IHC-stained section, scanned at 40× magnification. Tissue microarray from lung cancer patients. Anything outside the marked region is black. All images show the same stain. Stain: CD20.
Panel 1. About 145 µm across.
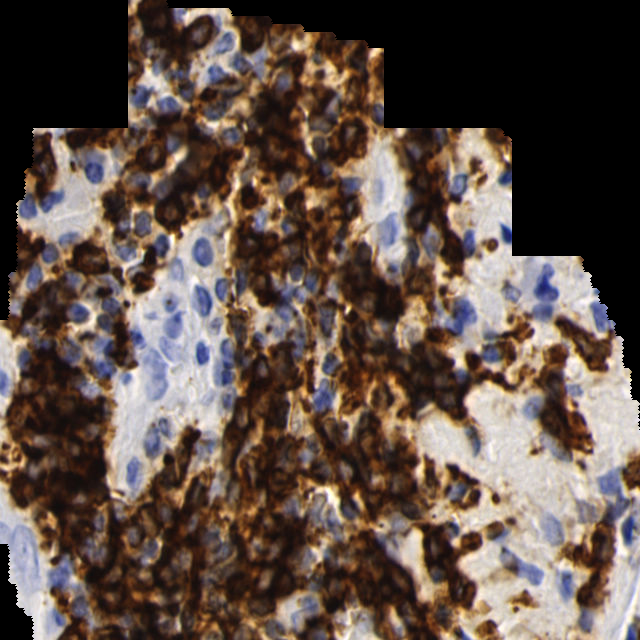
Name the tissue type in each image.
Immune cells.
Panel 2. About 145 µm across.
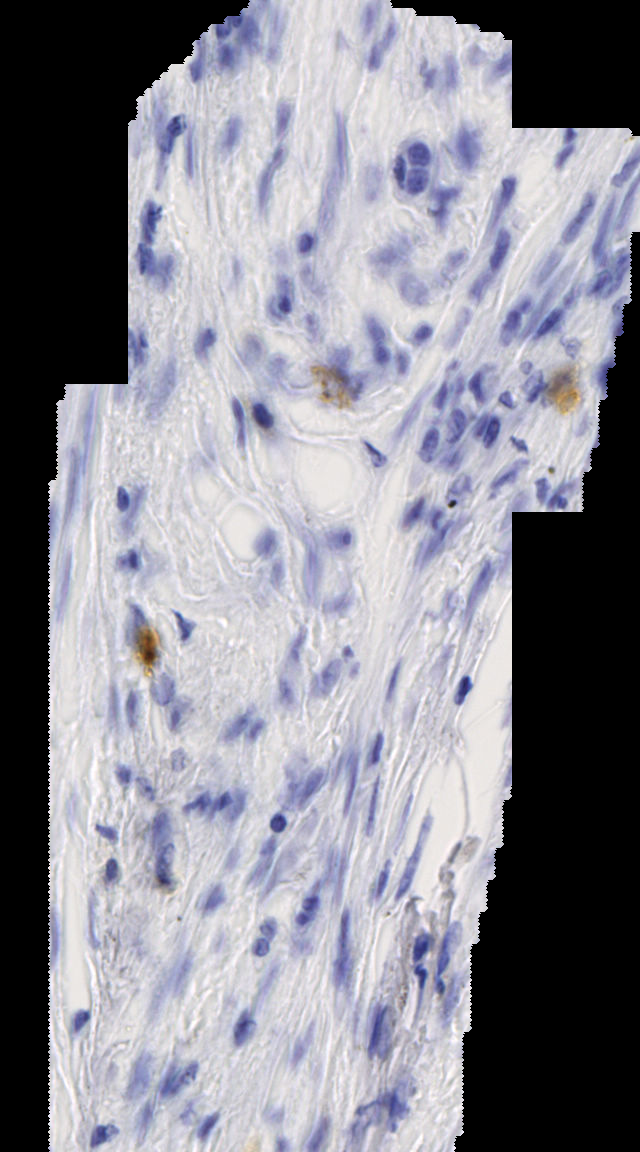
Stromal tissue.
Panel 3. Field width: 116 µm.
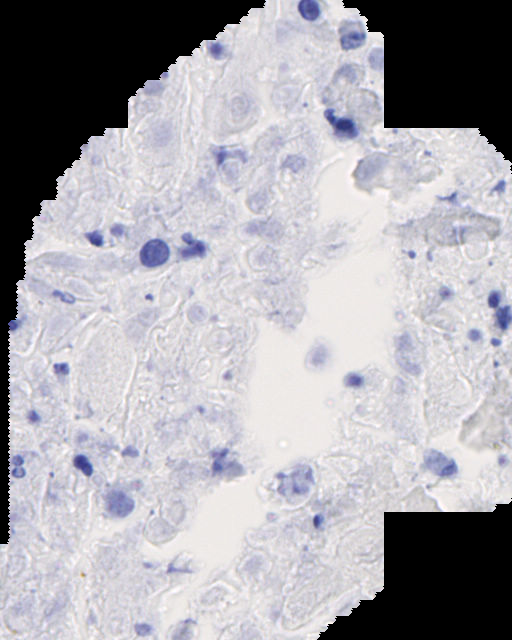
Necrosis.